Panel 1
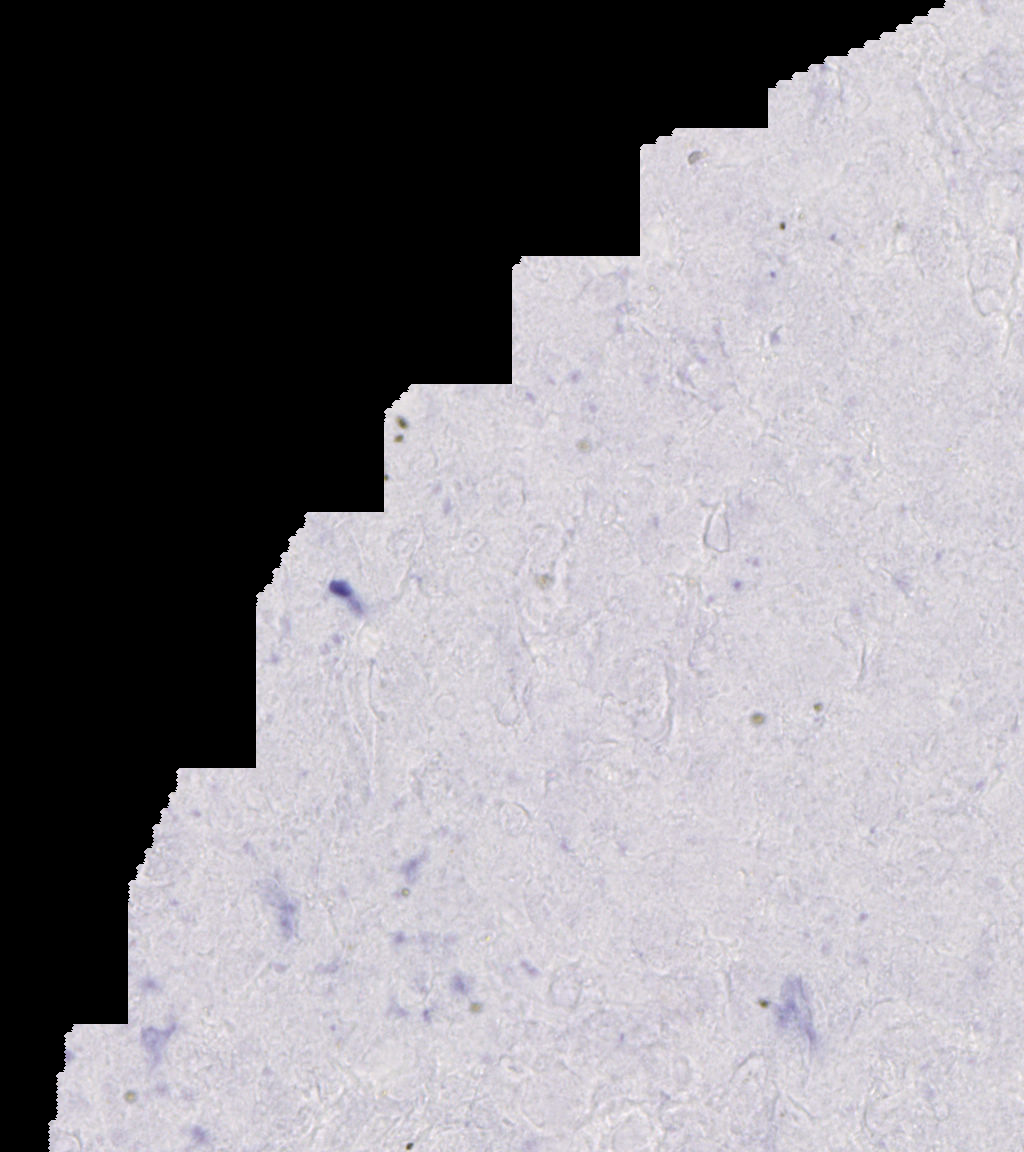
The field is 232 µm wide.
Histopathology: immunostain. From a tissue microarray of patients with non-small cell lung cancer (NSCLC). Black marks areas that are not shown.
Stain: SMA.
The field consists mainly of necrotic tissue.
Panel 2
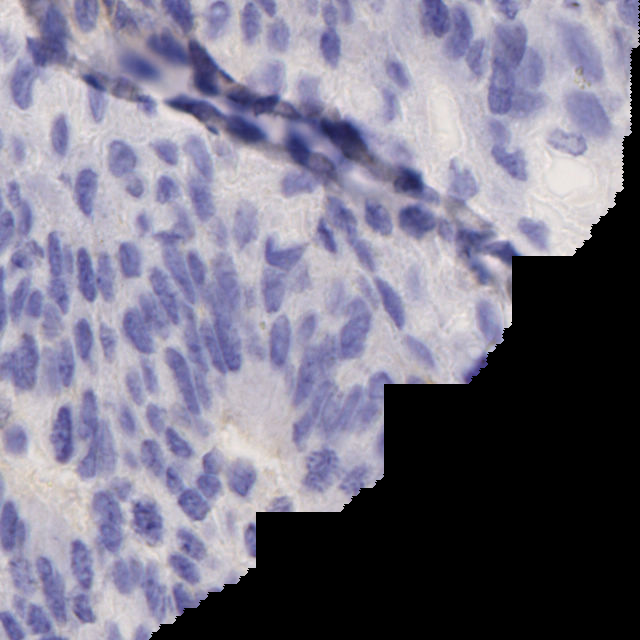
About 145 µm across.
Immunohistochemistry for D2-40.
Tissue type: tumor.